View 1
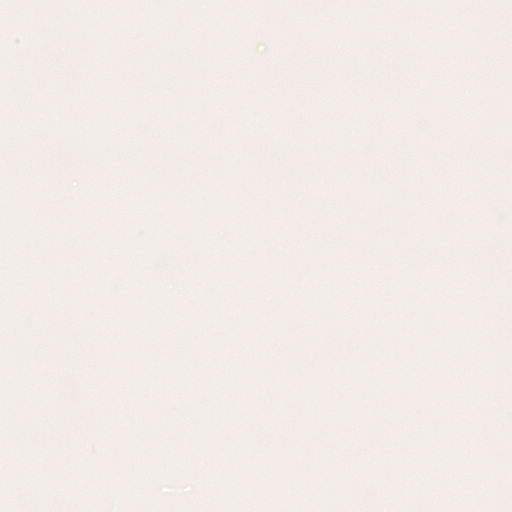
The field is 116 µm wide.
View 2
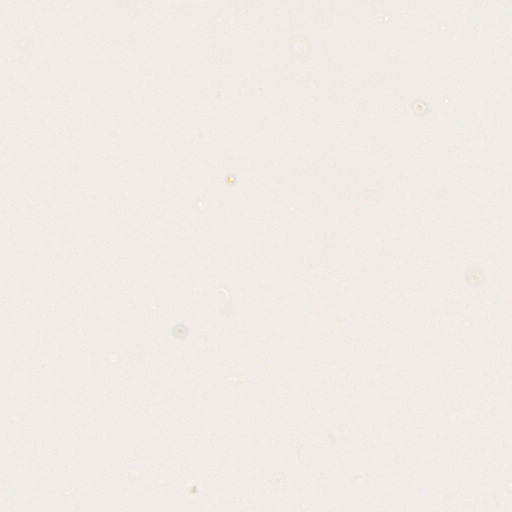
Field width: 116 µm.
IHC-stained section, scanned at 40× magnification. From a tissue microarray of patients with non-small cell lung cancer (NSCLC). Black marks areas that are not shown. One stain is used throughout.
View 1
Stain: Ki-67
Tissue: background
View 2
Tissue: background